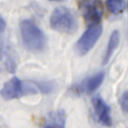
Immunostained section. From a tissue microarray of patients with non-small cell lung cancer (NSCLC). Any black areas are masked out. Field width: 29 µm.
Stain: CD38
Tissue: alveoli